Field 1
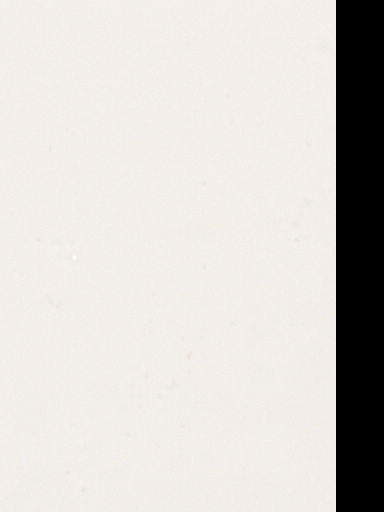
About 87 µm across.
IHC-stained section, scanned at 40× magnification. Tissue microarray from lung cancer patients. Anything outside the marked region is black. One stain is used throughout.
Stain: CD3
Tissue: background
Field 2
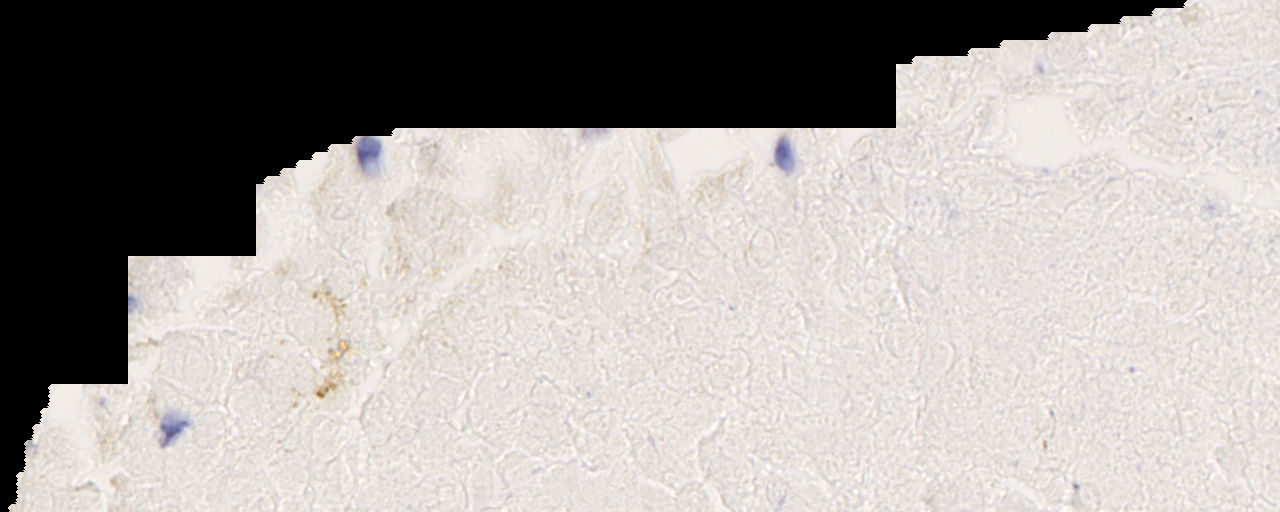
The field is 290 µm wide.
Tissue: necrosis
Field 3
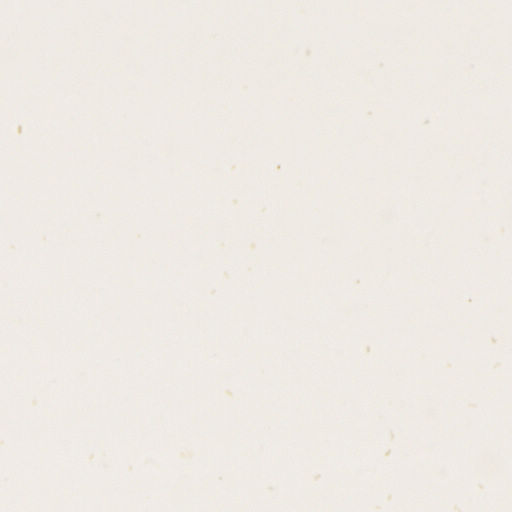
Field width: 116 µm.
Tissue: background
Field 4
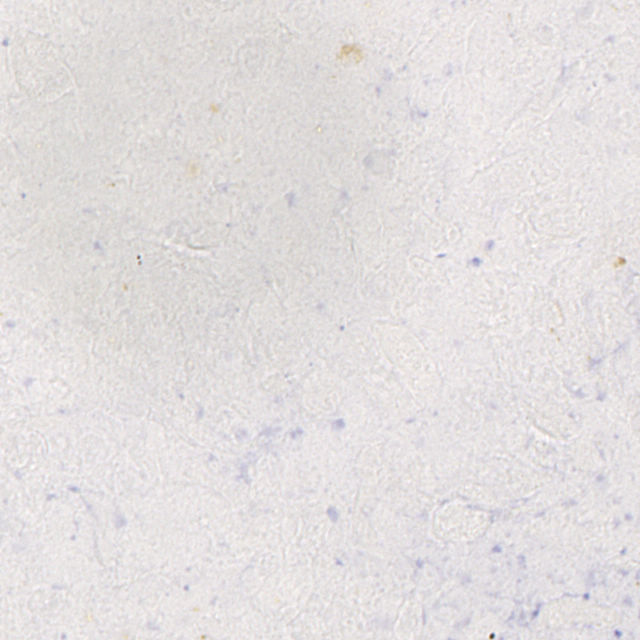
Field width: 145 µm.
Tissue: necrosis
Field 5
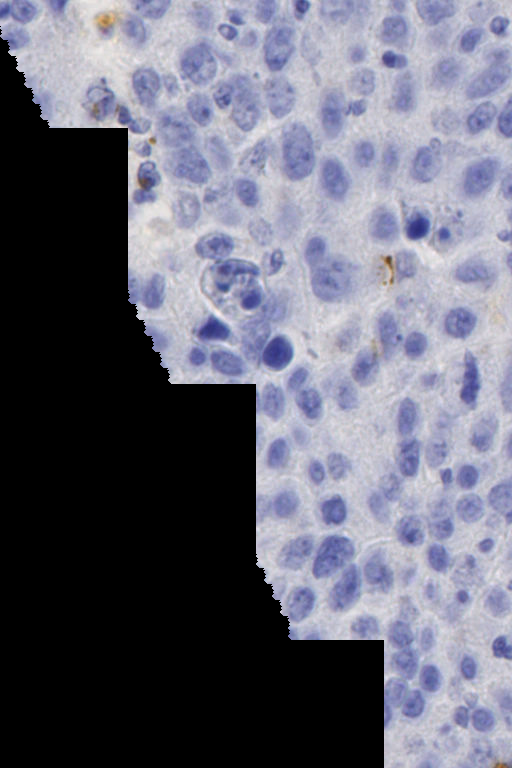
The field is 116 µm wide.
Tissue: tumor
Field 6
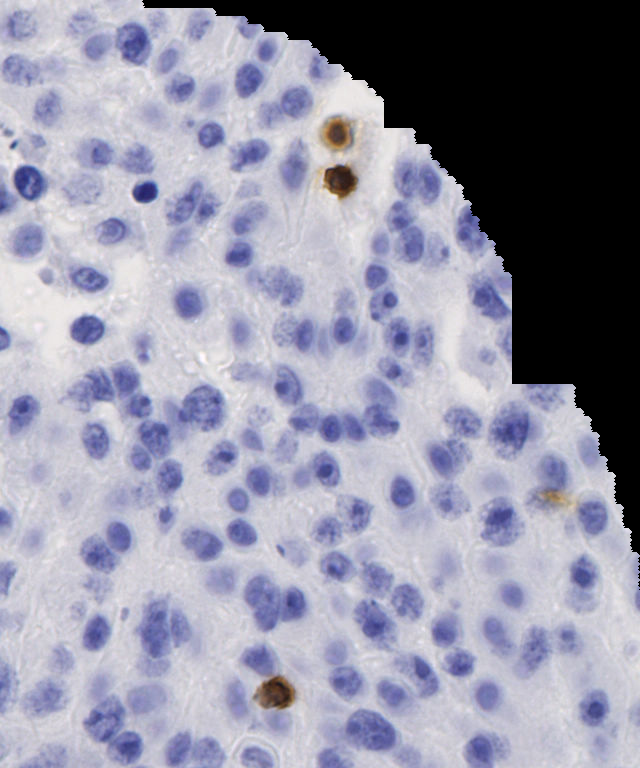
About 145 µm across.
Tissue: tumor